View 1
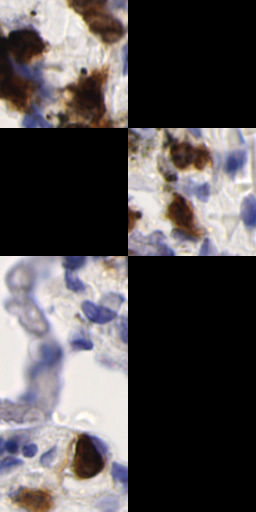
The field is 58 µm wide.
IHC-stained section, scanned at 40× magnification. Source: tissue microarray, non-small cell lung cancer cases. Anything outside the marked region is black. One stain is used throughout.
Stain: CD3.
Alveolar tissue.
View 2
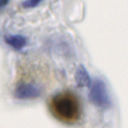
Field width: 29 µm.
Predominantly alveolar tissue.